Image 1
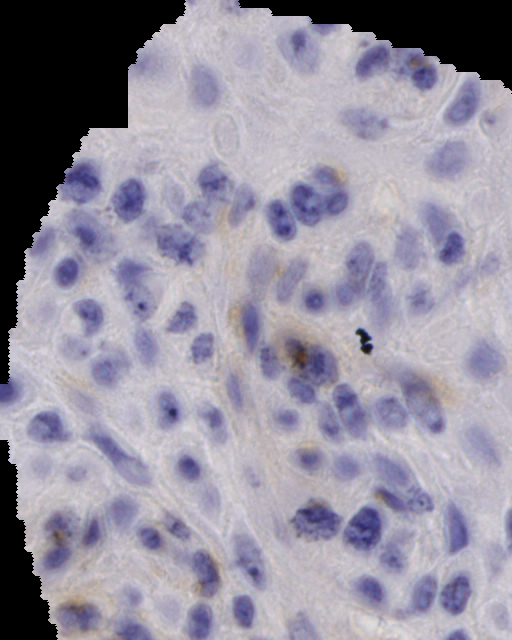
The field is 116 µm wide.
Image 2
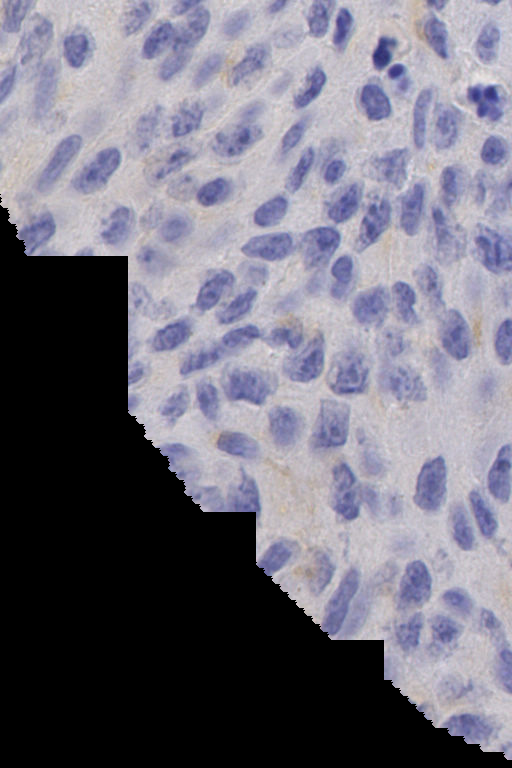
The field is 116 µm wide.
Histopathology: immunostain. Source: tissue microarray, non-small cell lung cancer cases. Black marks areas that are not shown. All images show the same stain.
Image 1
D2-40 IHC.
{"tissue": "tumor"}
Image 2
{"tissue": "tumor"}